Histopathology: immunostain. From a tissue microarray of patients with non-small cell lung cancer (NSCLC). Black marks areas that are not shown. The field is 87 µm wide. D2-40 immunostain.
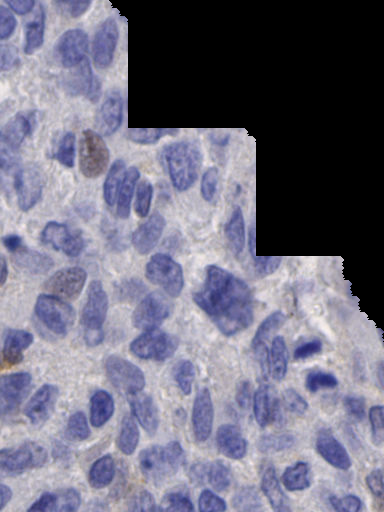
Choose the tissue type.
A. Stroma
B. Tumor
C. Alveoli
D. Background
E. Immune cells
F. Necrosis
B. Tumor